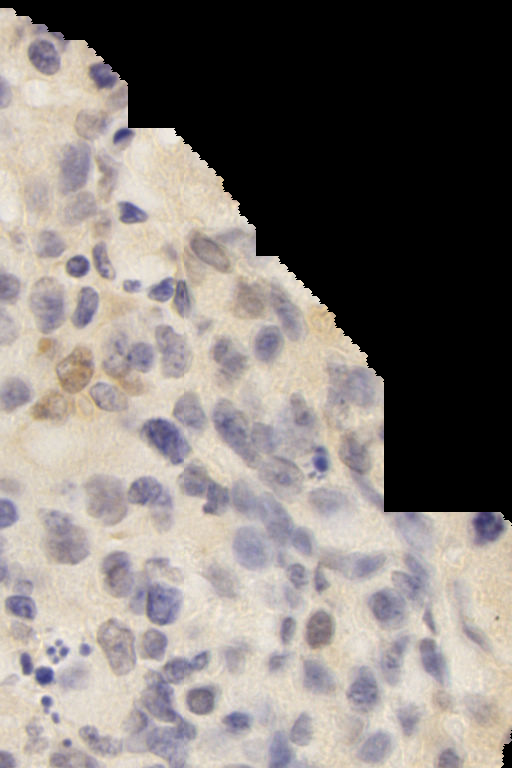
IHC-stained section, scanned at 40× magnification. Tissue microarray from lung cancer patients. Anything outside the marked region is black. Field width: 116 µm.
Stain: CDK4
Tissue: tumor